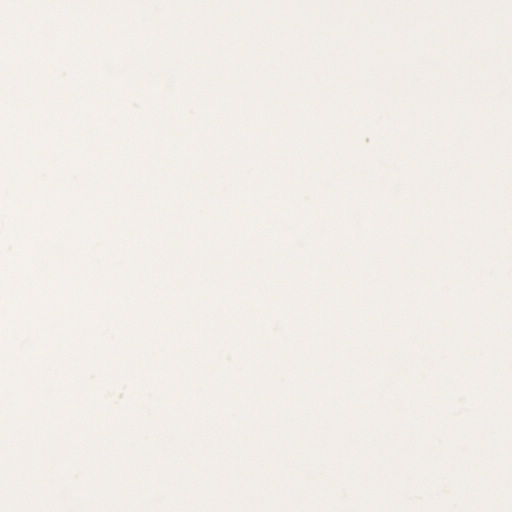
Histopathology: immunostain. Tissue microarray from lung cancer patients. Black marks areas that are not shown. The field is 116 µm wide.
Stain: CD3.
Labeled "background".